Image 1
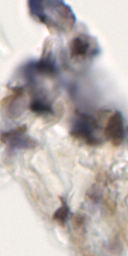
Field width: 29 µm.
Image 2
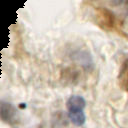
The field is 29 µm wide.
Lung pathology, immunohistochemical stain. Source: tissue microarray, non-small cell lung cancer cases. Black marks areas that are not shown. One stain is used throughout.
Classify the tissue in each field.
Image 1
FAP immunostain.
Alveolar tissue.
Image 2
Alveolar tissue.